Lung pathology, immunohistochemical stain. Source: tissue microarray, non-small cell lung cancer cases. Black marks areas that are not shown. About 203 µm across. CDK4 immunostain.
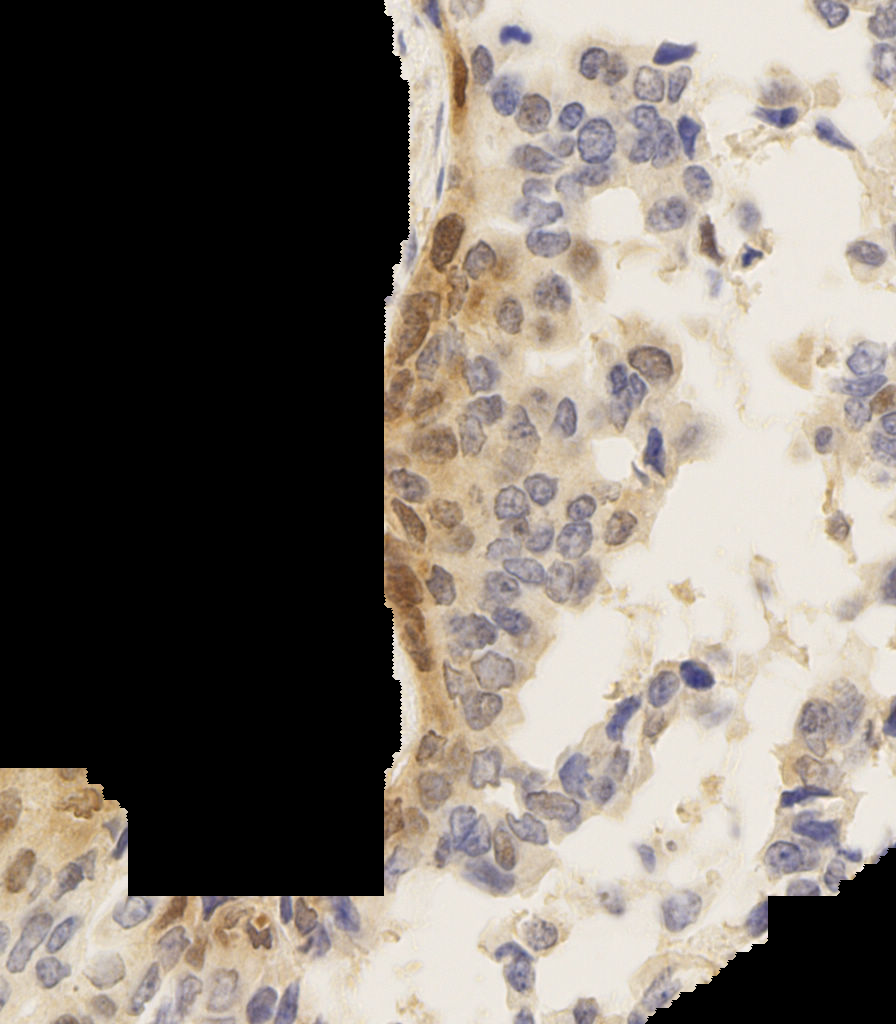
The region was marked as tumor cells.